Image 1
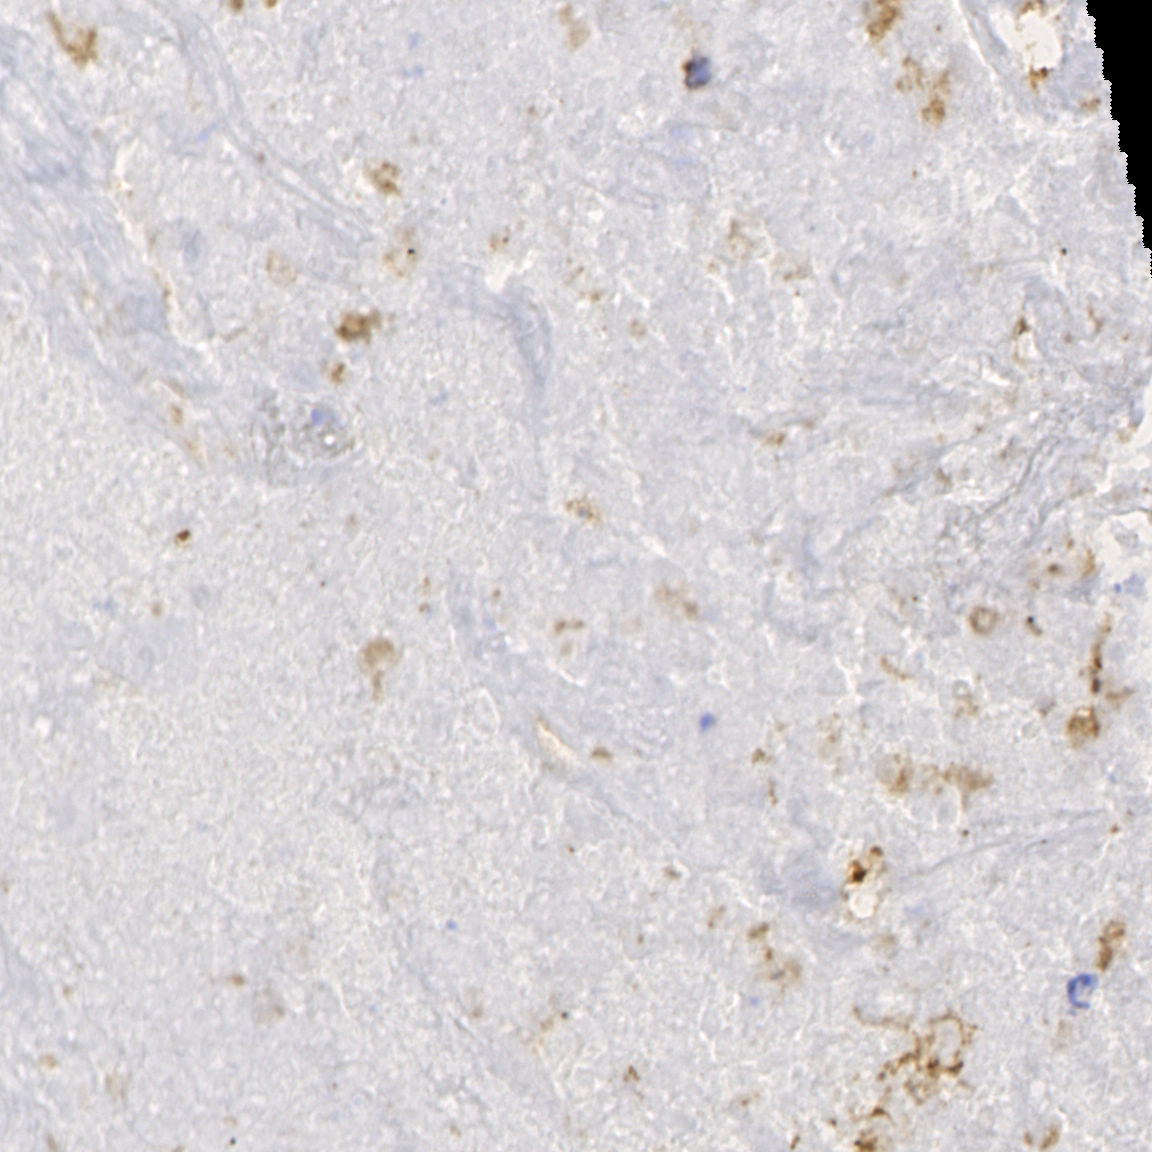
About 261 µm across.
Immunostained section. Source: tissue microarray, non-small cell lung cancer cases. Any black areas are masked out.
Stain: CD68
Tissue: necrosis
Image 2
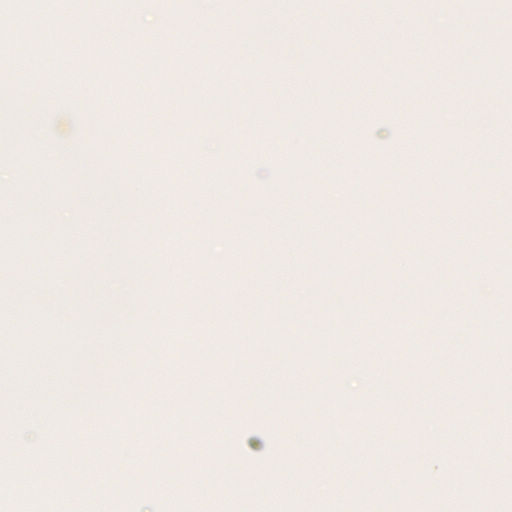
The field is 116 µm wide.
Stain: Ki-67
Tissue: background